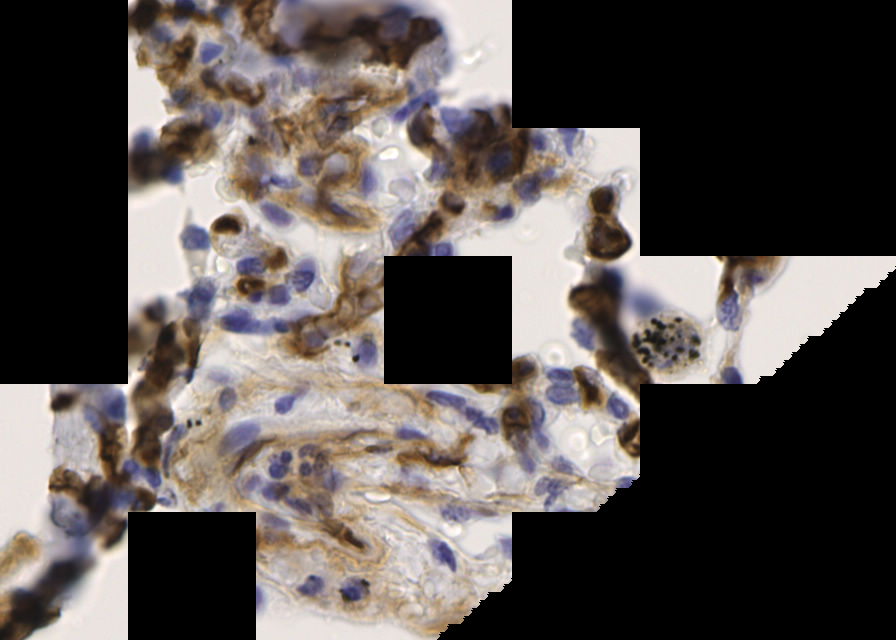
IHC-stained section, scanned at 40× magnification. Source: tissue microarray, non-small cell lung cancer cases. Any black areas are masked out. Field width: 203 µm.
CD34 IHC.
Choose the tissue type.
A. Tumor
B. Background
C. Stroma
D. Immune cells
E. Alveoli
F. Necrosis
E. Alveoli